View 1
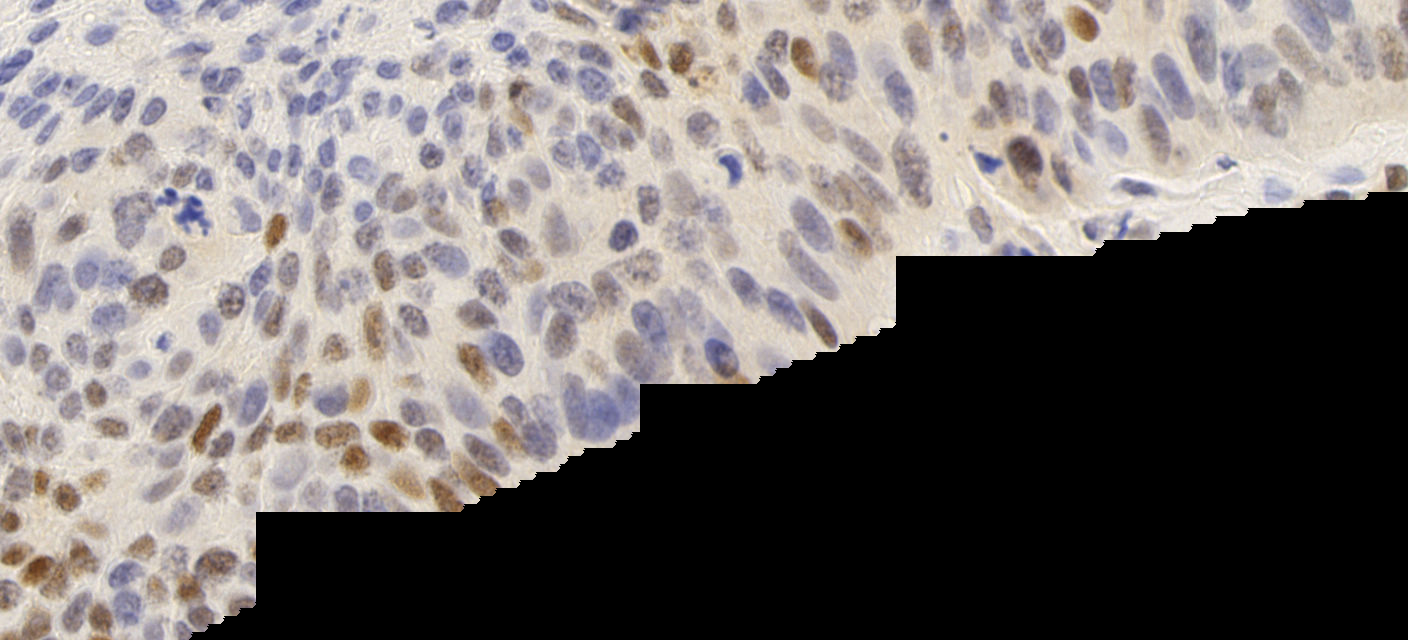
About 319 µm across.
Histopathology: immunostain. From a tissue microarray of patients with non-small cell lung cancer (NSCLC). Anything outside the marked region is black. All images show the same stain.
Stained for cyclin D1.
Tissue type: tumor.
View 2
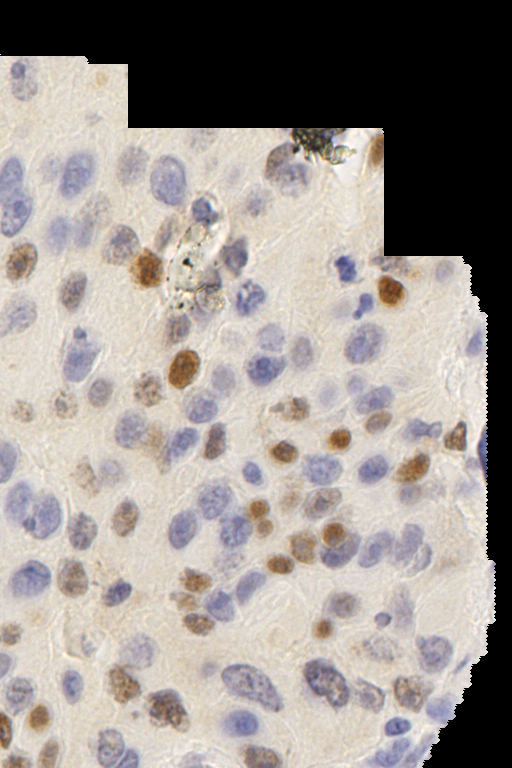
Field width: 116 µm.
Tumor.
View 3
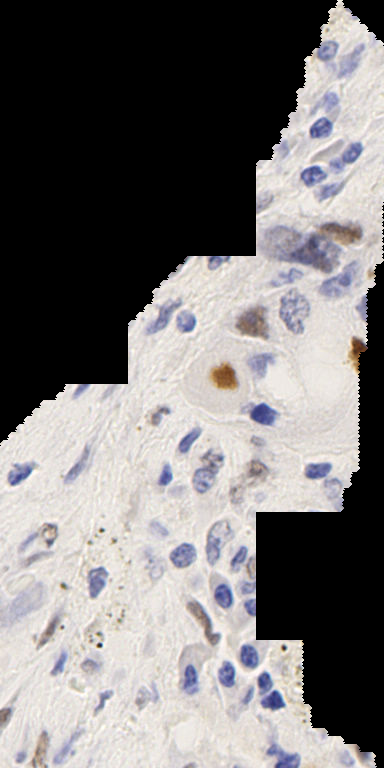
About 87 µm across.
The region was marked as stromal tissue.
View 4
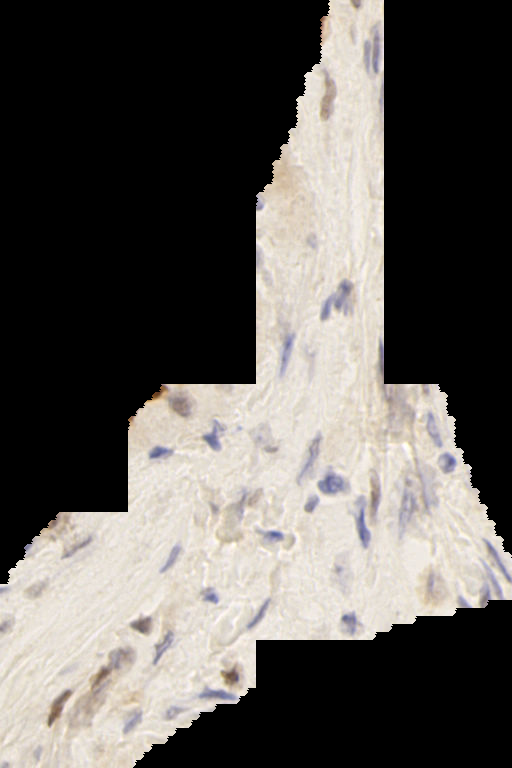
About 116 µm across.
The region was marked as stromal tissue.
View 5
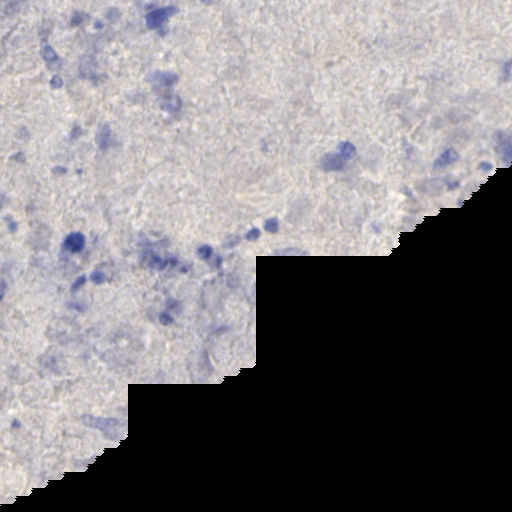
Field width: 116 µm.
Tissue type: necrotic tissue.
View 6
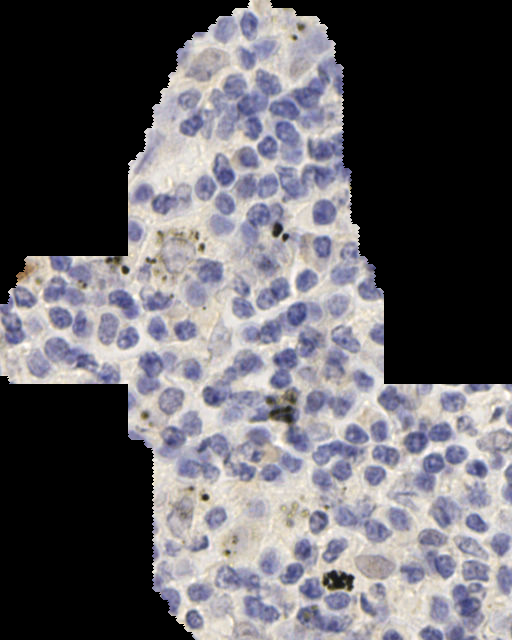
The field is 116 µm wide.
This field shows immune cells.